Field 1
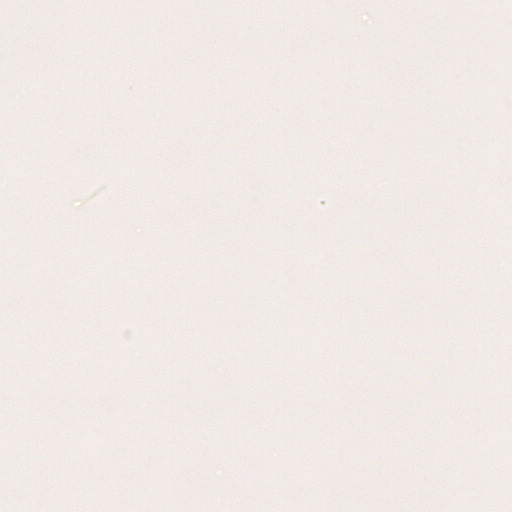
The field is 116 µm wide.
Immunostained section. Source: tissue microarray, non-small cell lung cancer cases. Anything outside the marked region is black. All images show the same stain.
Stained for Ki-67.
Labeled "background".
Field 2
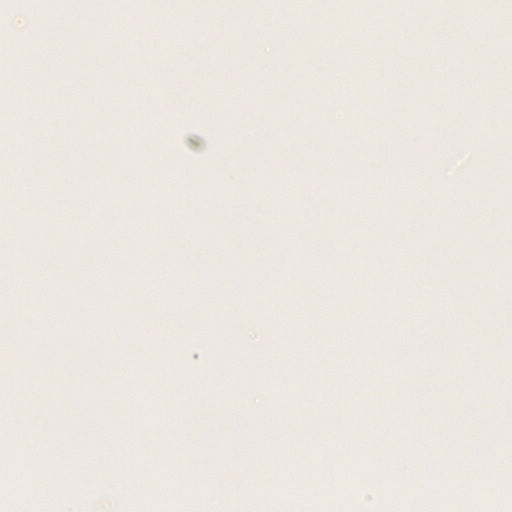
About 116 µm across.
Tissue type: background.
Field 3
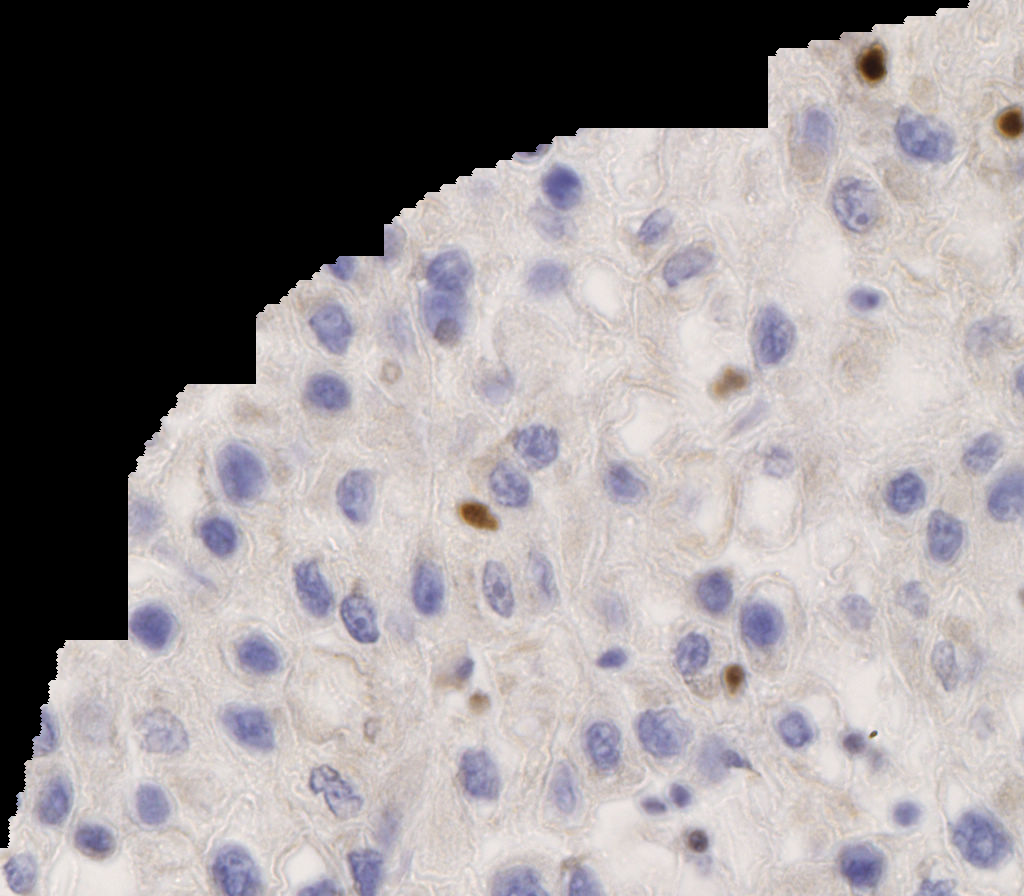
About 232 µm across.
The field consists mainly of tumor tissue.